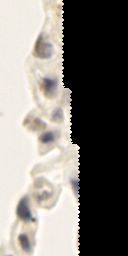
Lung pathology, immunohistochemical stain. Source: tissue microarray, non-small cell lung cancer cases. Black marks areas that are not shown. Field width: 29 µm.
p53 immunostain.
{"tissue": "alveoli"}